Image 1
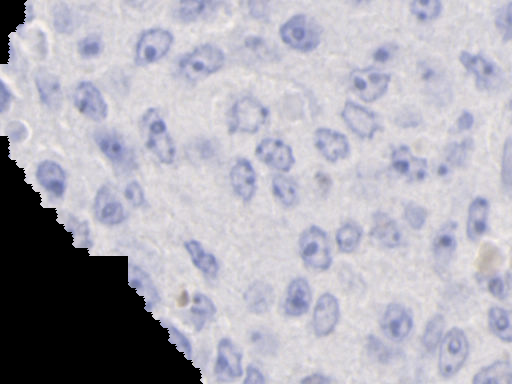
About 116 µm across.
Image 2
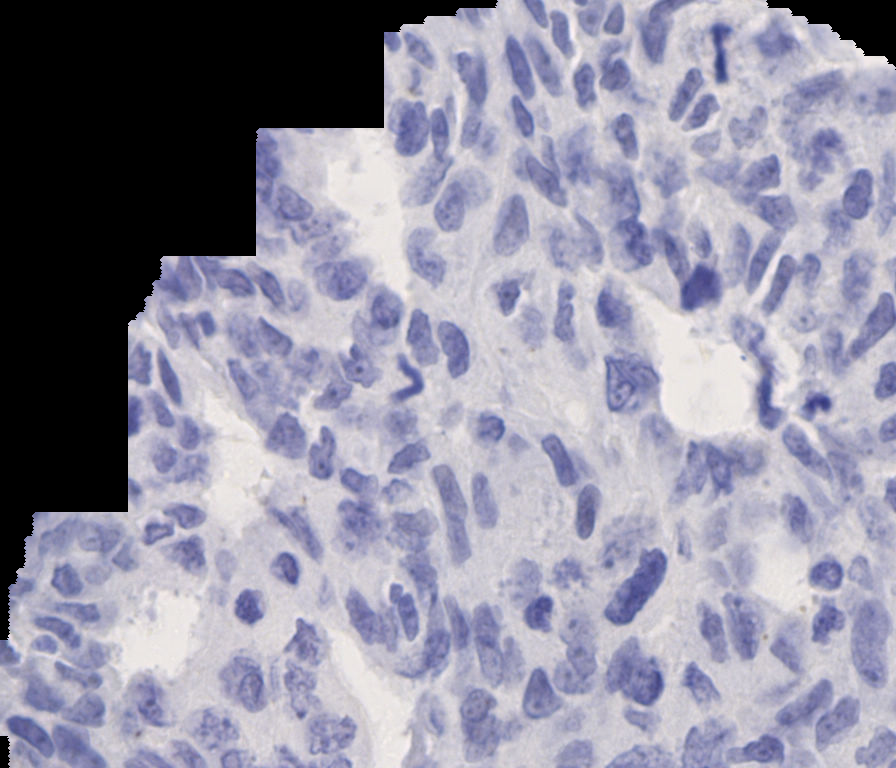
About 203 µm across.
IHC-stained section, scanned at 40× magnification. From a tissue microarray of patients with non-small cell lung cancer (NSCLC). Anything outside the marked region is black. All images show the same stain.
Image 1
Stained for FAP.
Predominantly tumor cells.
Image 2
Tissue type: tumor cells.